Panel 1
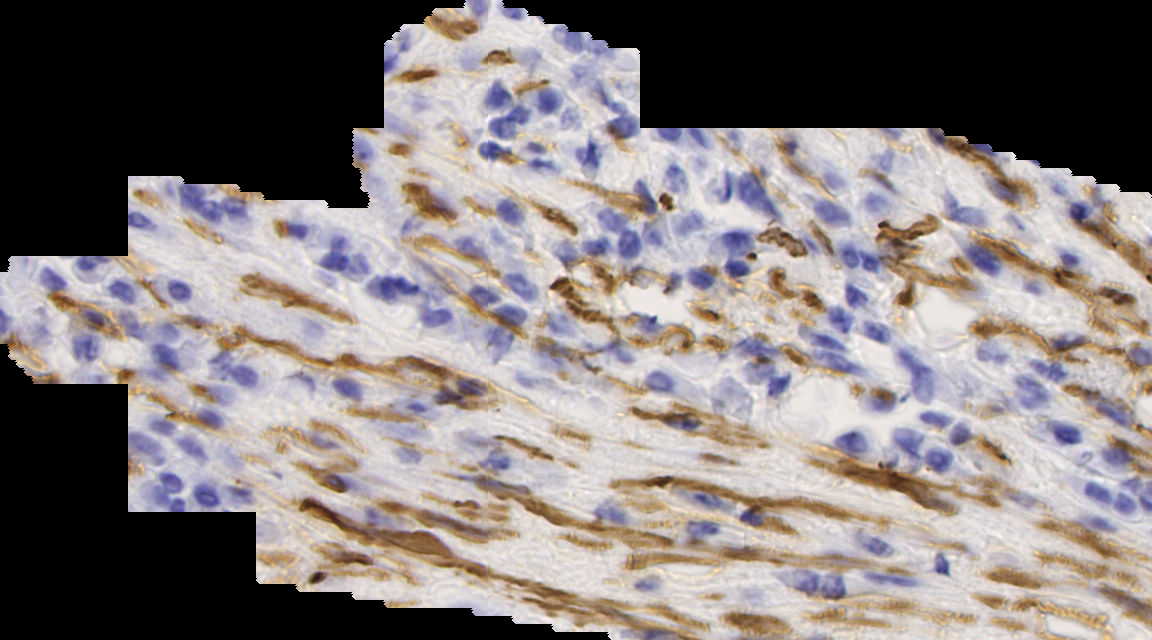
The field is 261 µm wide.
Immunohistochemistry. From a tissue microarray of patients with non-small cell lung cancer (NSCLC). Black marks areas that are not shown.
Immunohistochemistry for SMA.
Predominantly stroma.
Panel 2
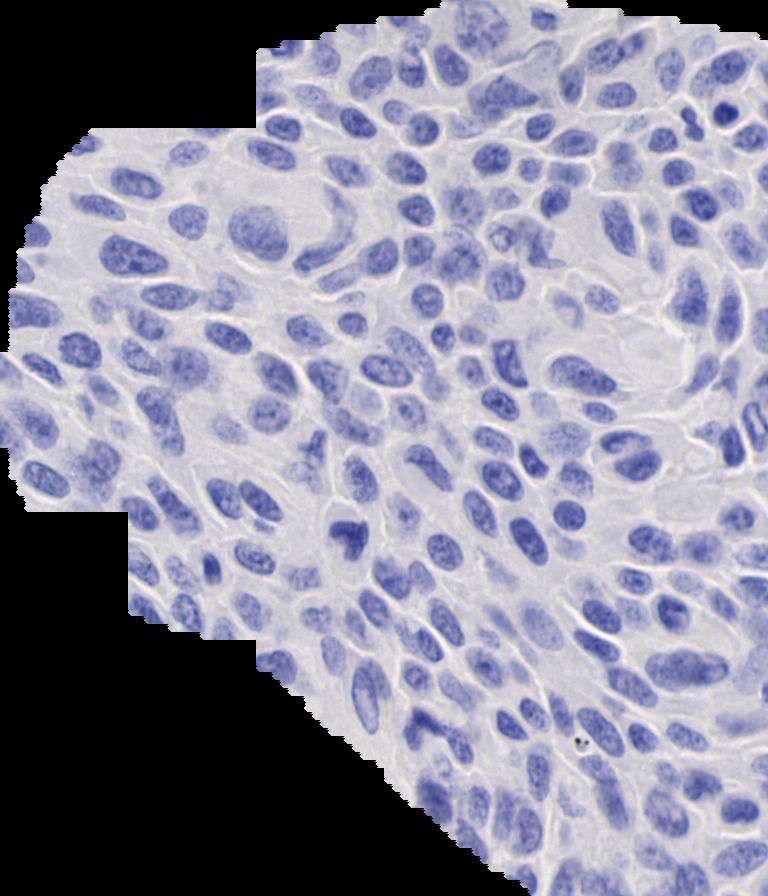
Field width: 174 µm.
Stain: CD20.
The region was marked as tumor.
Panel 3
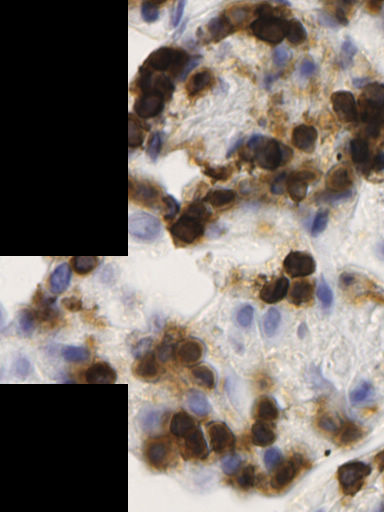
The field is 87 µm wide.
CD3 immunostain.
Tissue type: alveoli.
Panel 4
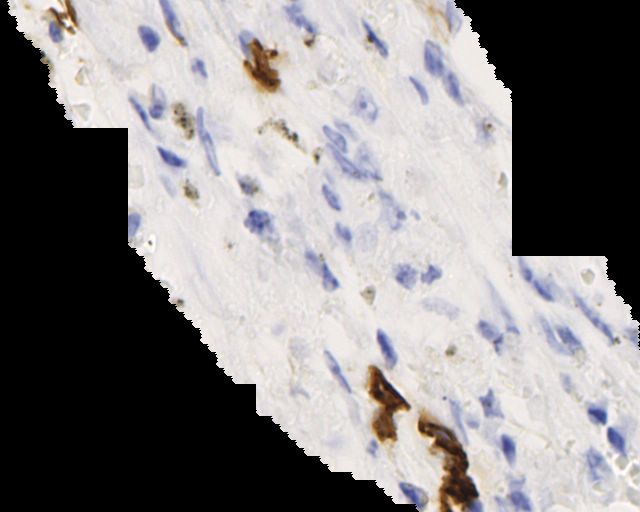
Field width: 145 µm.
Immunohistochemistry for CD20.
The field consists mainly of stroma.